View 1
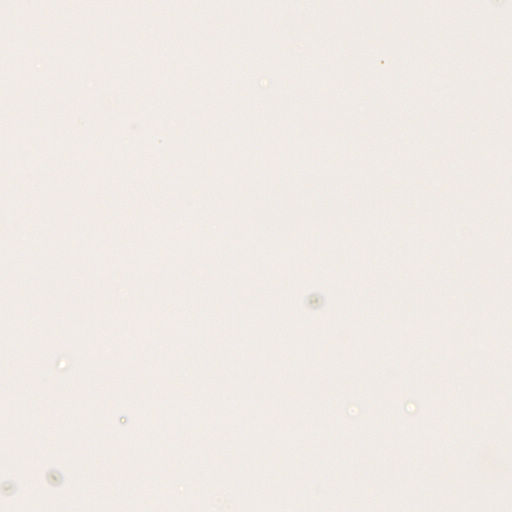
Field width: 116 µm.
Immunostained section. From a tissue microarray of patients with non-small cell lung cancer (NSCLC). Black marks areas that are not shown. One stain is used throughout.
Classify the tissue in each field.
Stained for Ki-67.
Background.
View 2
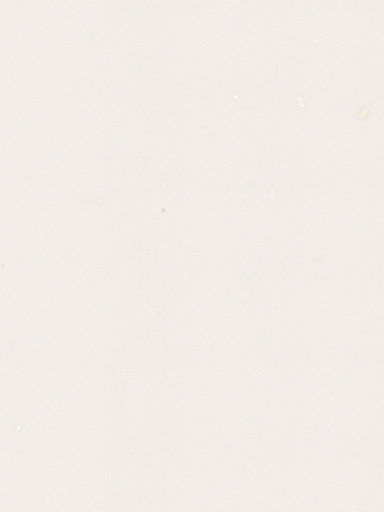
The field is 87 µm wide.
Background.
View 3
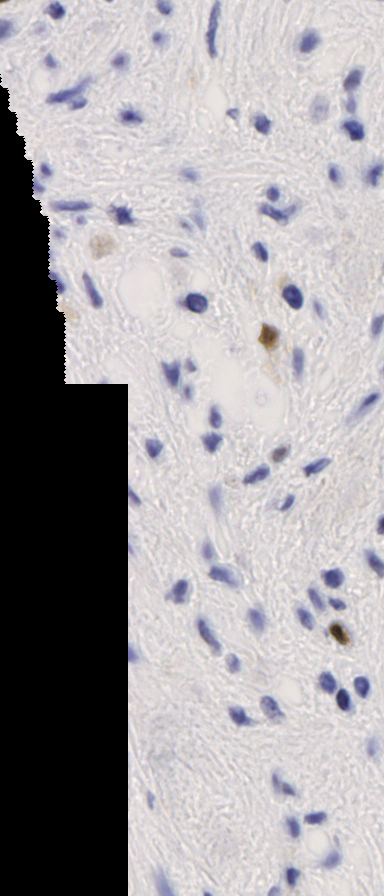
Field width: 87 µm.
Stroma.
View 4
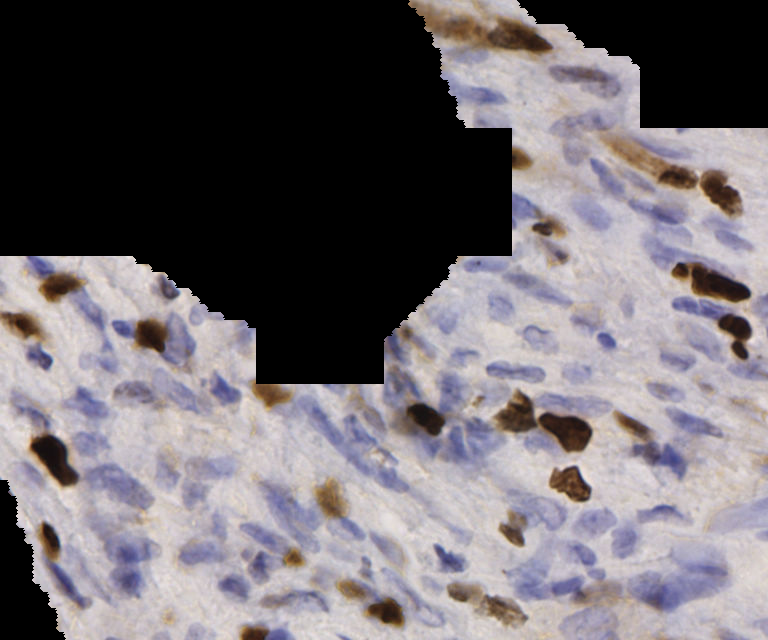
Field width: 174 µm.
Stroma.